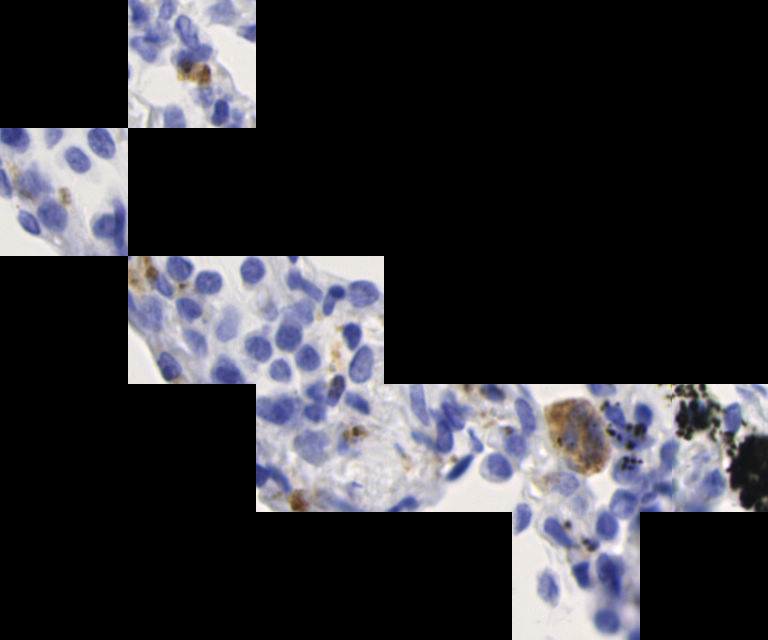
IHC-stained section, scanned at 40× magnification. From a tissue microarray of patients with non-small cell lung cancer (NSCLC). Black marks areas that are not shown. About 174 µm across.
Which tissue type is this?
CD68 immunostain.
Alveolar tissue.